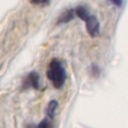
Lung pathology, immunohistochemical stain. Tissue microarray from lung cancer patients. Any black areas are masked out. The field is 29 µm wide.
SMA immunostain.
{"tissue": "alveoli"}